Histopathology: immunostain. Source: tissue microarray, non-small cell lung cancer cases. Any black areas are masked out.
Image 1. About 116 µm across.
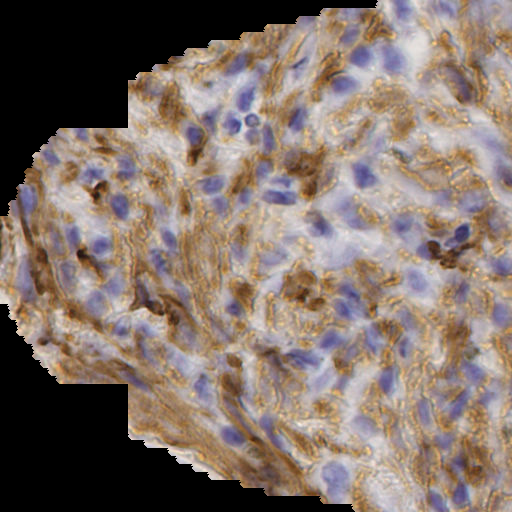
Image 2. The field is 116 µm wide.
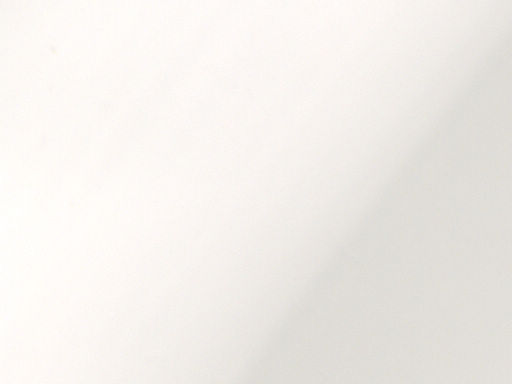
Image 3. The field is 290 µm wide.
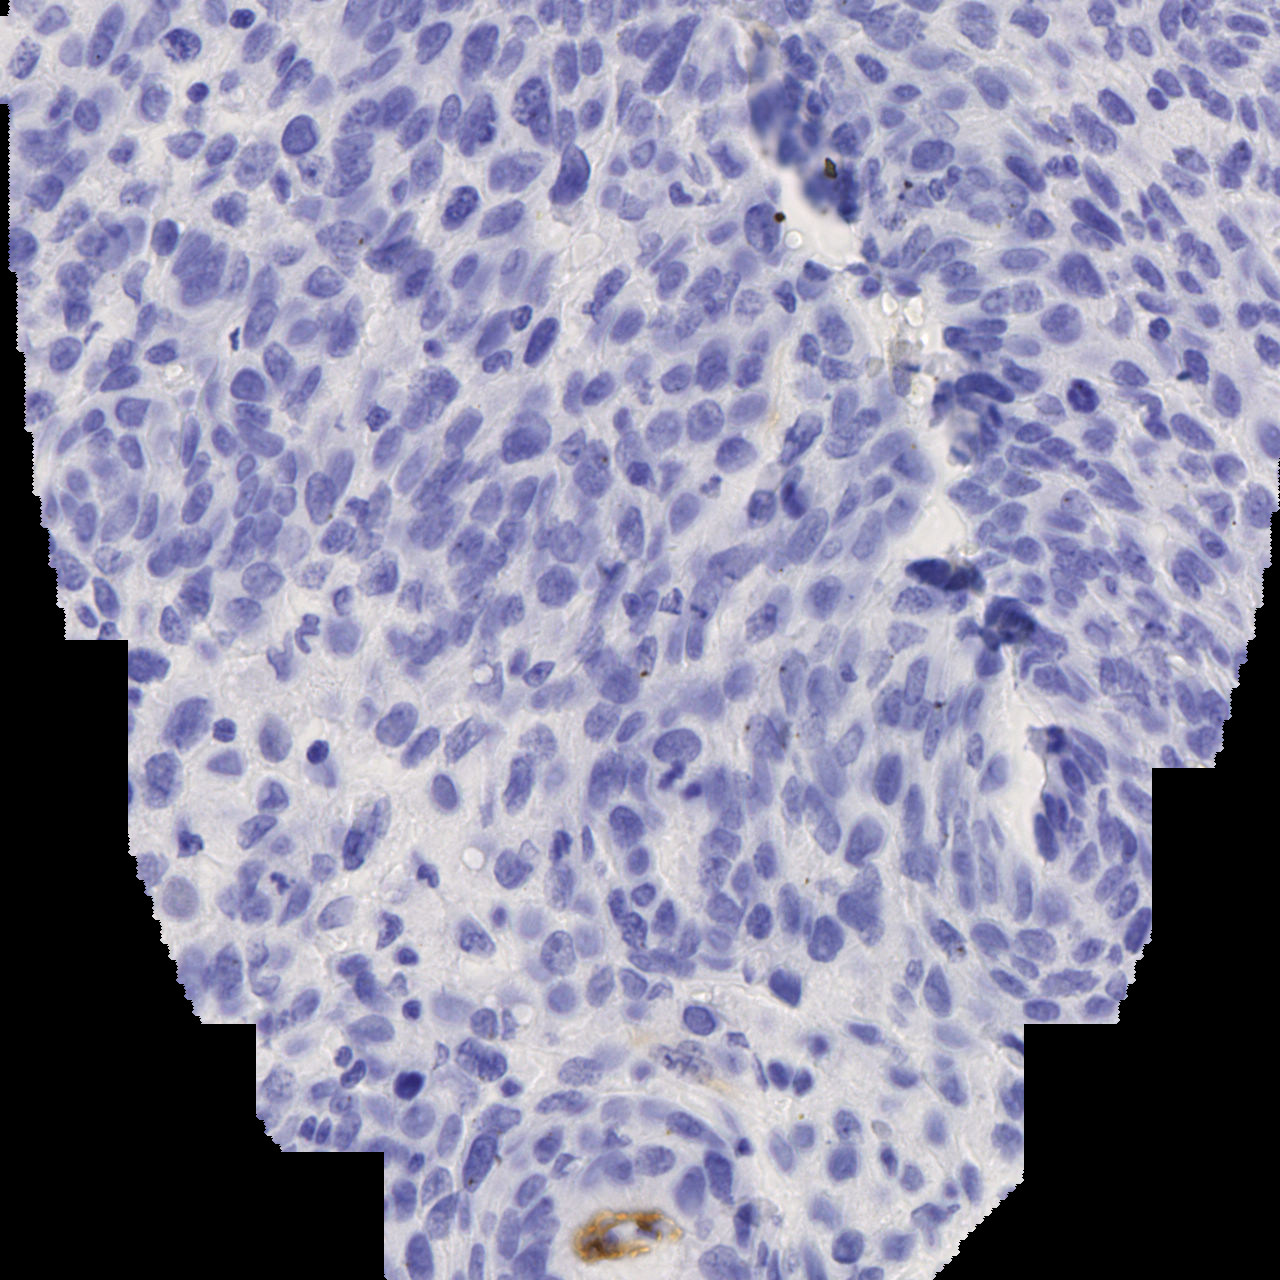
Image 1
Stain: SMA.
Predominantly stroma.
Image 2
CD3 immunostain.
Labeled "background".
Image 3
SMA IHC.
Tissue type: tumor tissue.